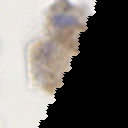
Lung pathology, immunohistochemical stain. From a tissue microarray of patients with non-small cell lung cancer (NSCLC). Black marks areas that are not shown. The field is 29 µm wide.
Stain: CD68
Tissue: alveoli